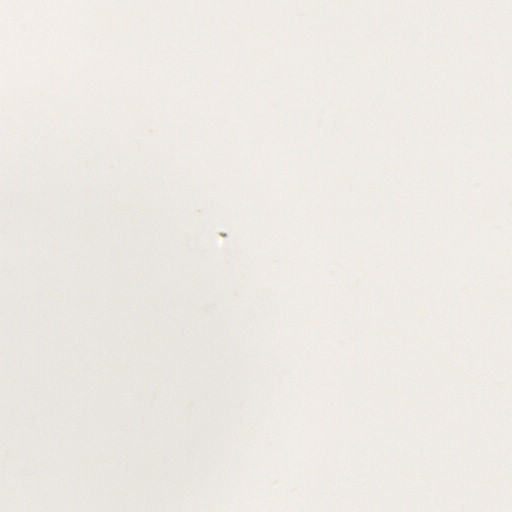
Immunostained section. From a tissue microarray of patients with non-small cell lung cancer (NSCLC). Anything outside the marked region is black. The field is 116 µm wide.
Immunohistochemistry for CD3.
Tissue type: background.